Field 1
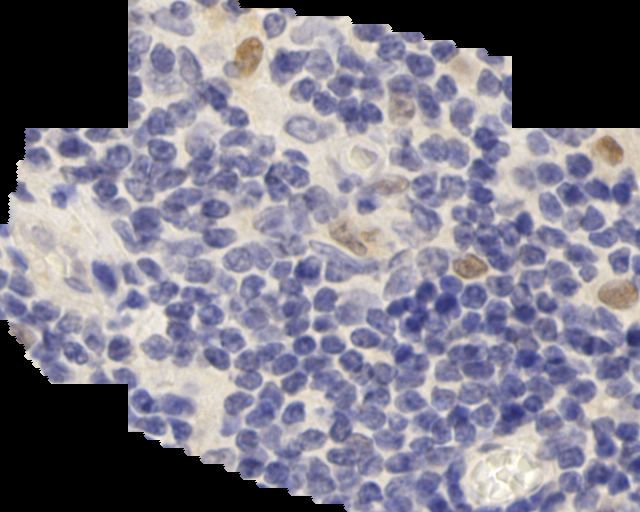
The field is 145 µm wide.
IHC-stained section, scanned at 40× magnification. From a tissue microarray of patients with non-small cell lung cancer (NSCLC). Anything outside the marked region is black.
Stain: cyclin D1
Tissue: immune cells
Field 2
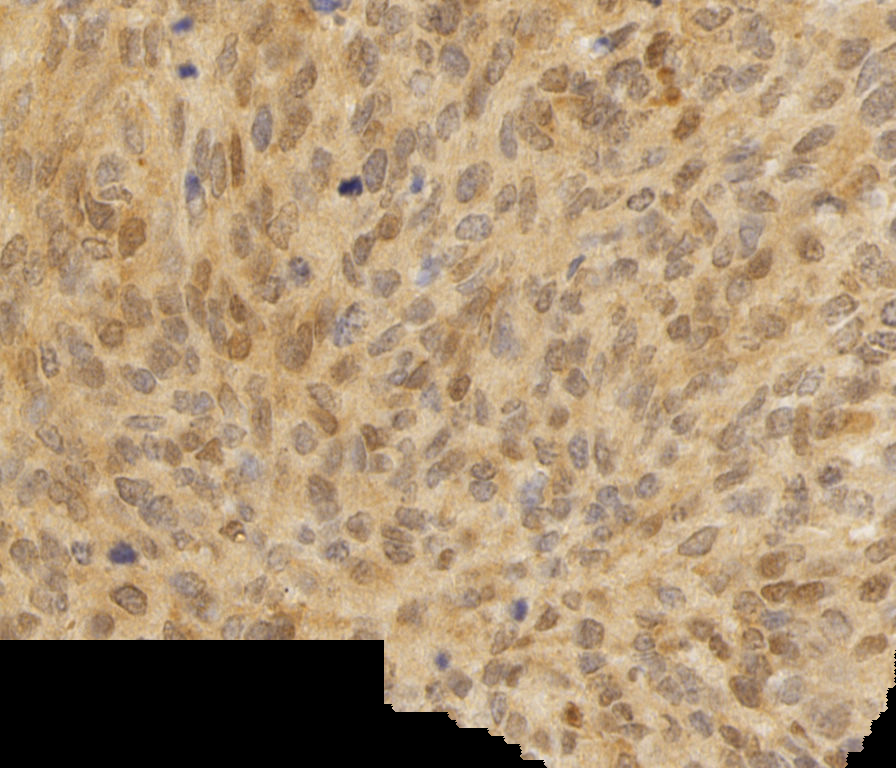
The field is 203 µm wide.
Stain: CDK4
Tissue: tumor
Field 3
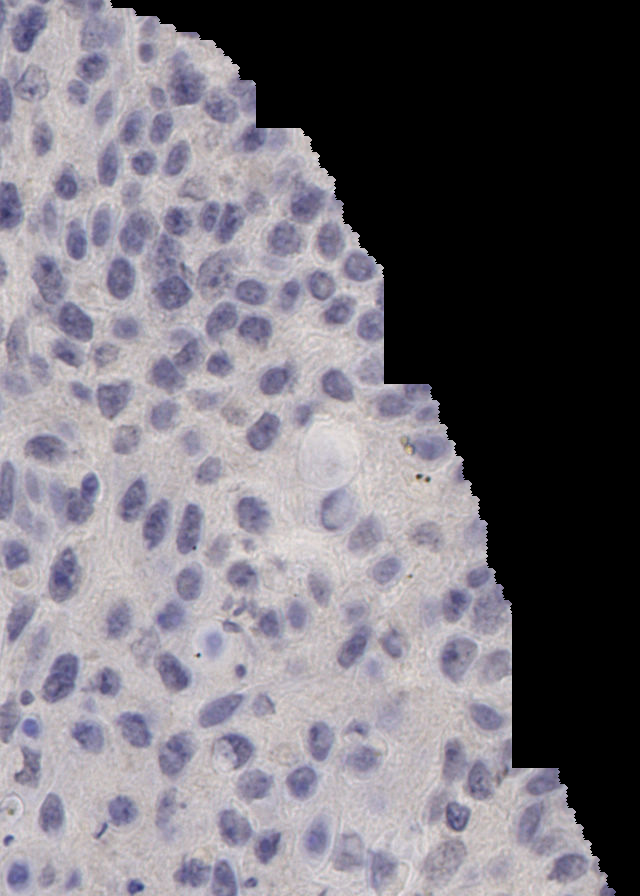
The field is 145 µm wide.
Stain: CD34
Tissue: tumor